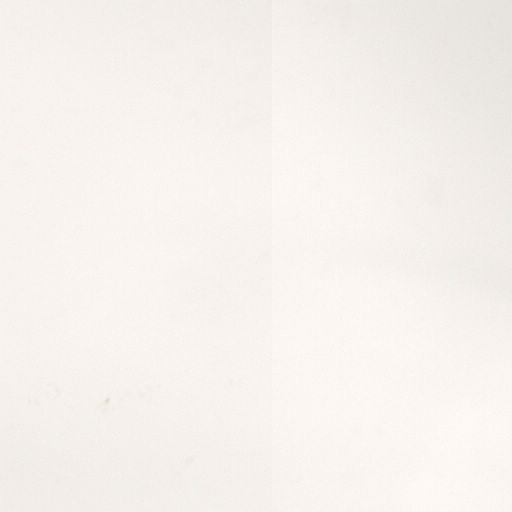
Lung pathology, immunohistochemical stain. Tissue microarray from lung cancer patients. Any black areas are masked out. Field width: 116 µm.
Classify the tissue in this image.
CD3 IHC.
Background.